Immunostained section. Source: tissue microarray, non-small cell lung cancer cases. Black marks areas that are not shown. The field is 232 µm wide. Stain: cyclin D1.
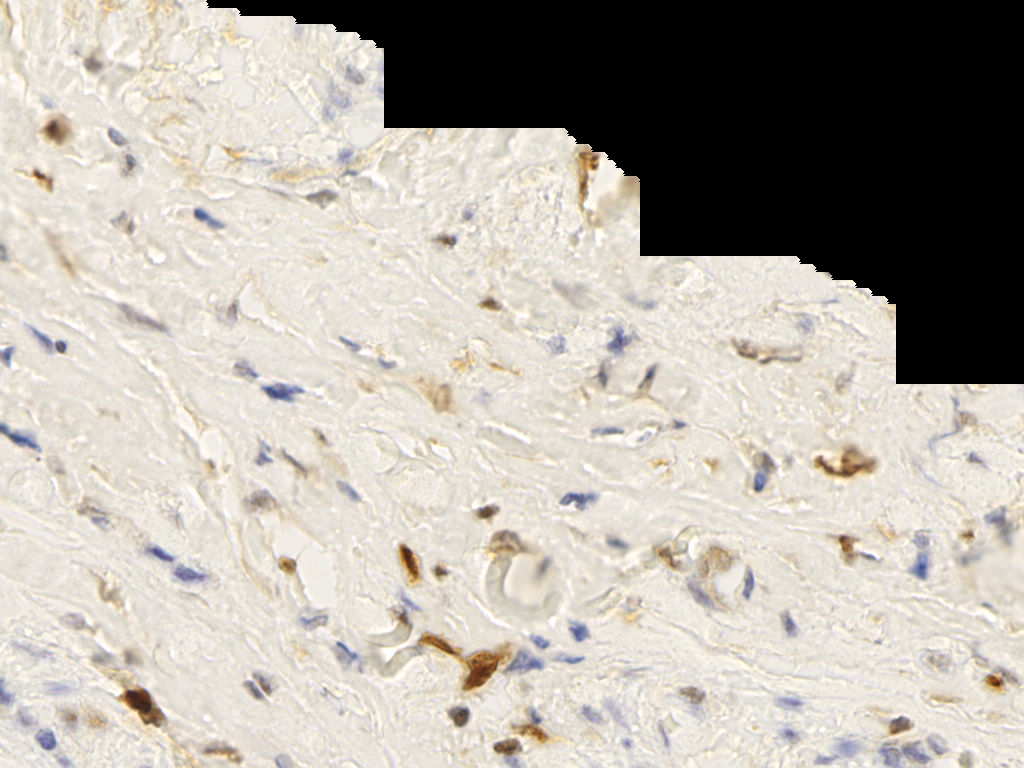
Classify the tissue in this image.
Stroma.